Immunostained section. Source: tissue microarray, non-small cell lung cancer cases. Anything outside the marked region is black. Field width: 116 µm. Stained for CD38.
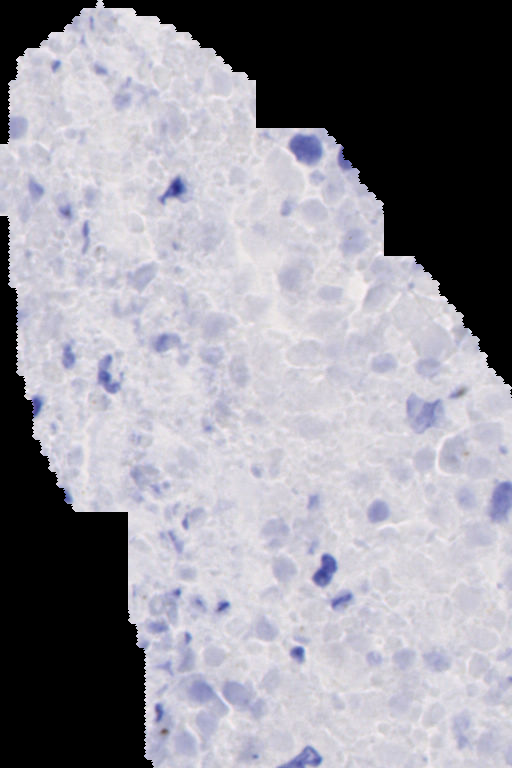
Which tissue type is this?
Necrotic tissue.